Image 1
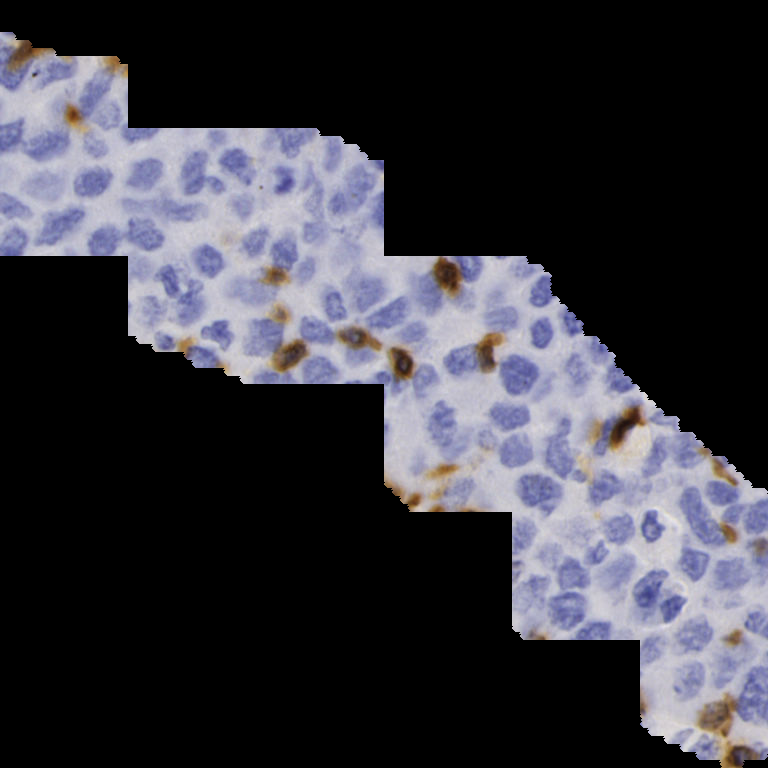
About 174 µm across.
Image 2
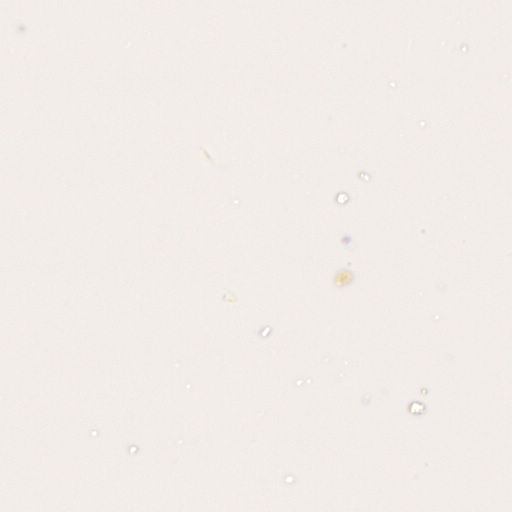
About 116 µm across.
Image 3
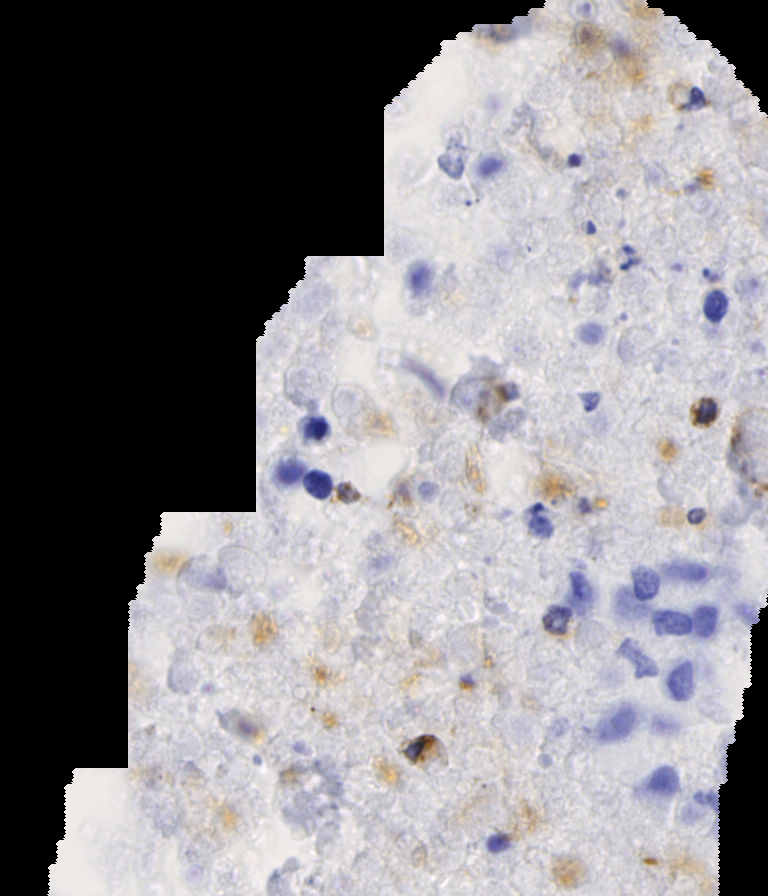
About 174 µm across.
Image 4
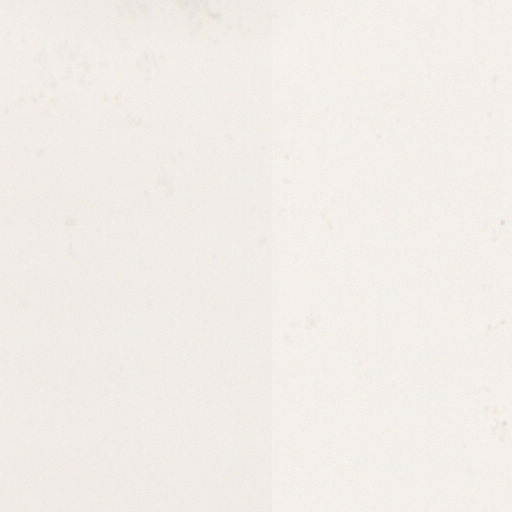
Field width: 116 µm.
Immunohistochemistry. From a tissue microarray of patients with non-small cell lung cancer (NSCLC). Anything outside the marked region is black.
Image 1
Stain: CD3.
Tumor.
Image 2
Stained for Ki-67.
Background.
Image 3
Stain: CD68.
This field shows necrotic tissue.
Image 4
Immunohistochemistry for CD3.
Background.